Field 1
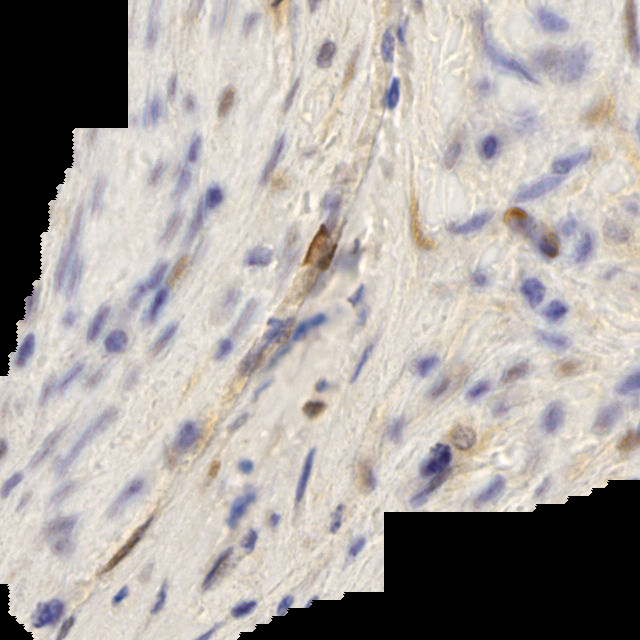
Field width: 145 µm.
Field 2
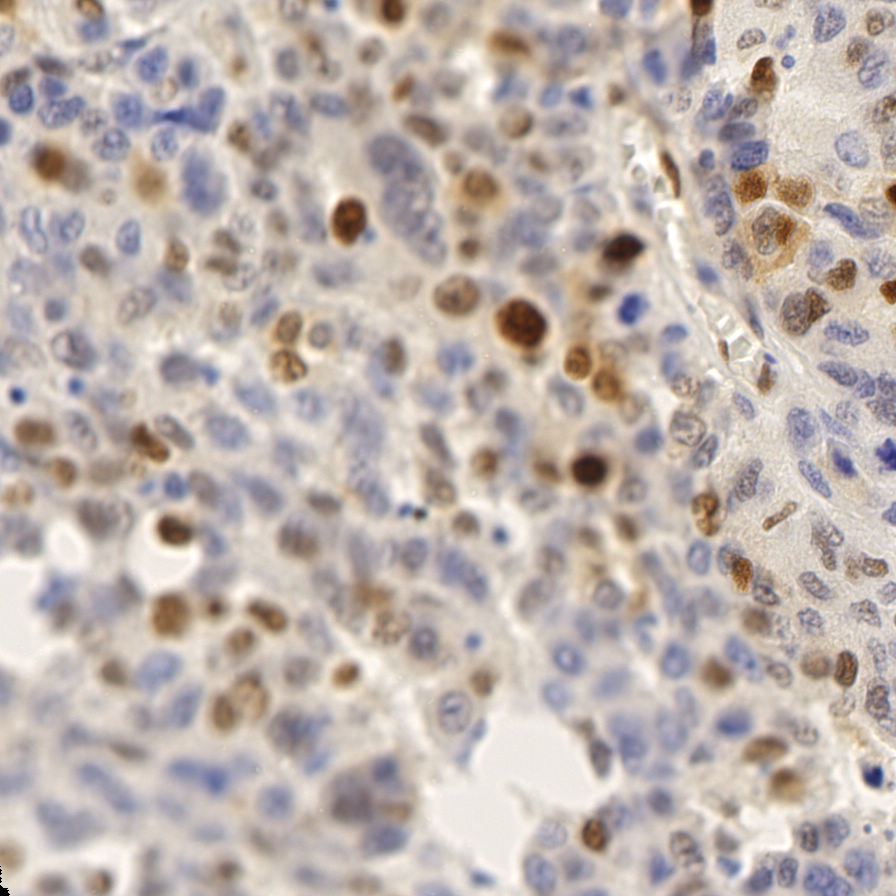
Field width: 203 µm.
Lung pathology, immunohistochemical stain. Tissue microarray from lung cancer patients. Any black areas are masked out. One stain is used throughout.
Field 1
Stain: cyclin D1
Tissue: stroma
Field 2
Tissue: tumor